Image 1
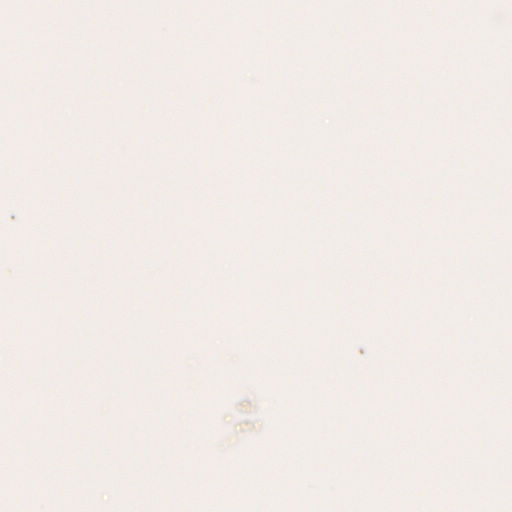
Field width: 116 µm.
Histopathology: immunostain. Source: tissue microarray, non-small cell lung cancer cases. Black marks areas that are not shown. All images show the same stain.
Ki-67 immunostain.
Labeled "background".
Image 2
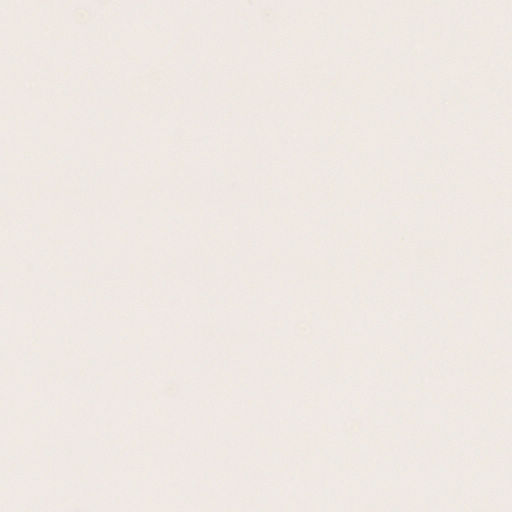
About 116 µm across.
Labeled "background".
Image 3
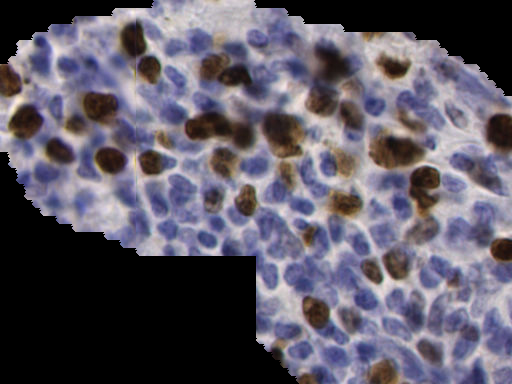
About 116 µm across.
Immune cells.